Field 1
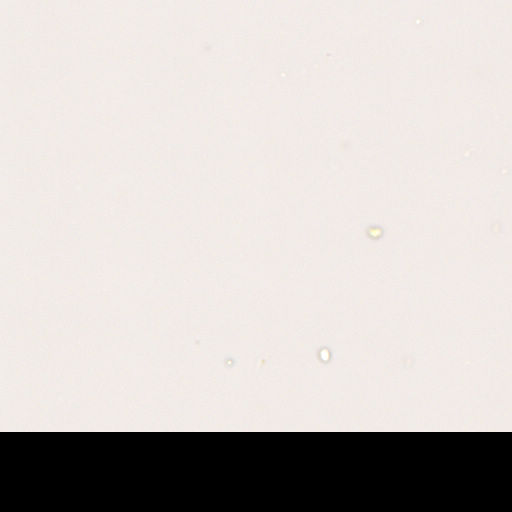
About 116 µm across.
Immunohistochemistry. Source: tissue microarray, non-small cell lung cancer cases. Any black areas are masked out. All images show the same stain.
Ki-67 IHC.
{"tissue": "background"}
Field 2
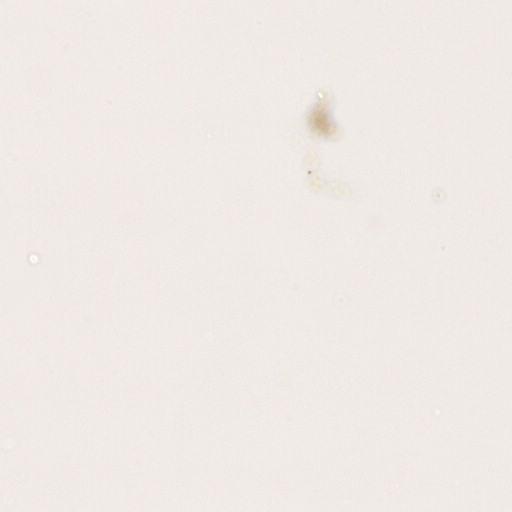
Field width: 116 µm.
{"tissue": "background"}
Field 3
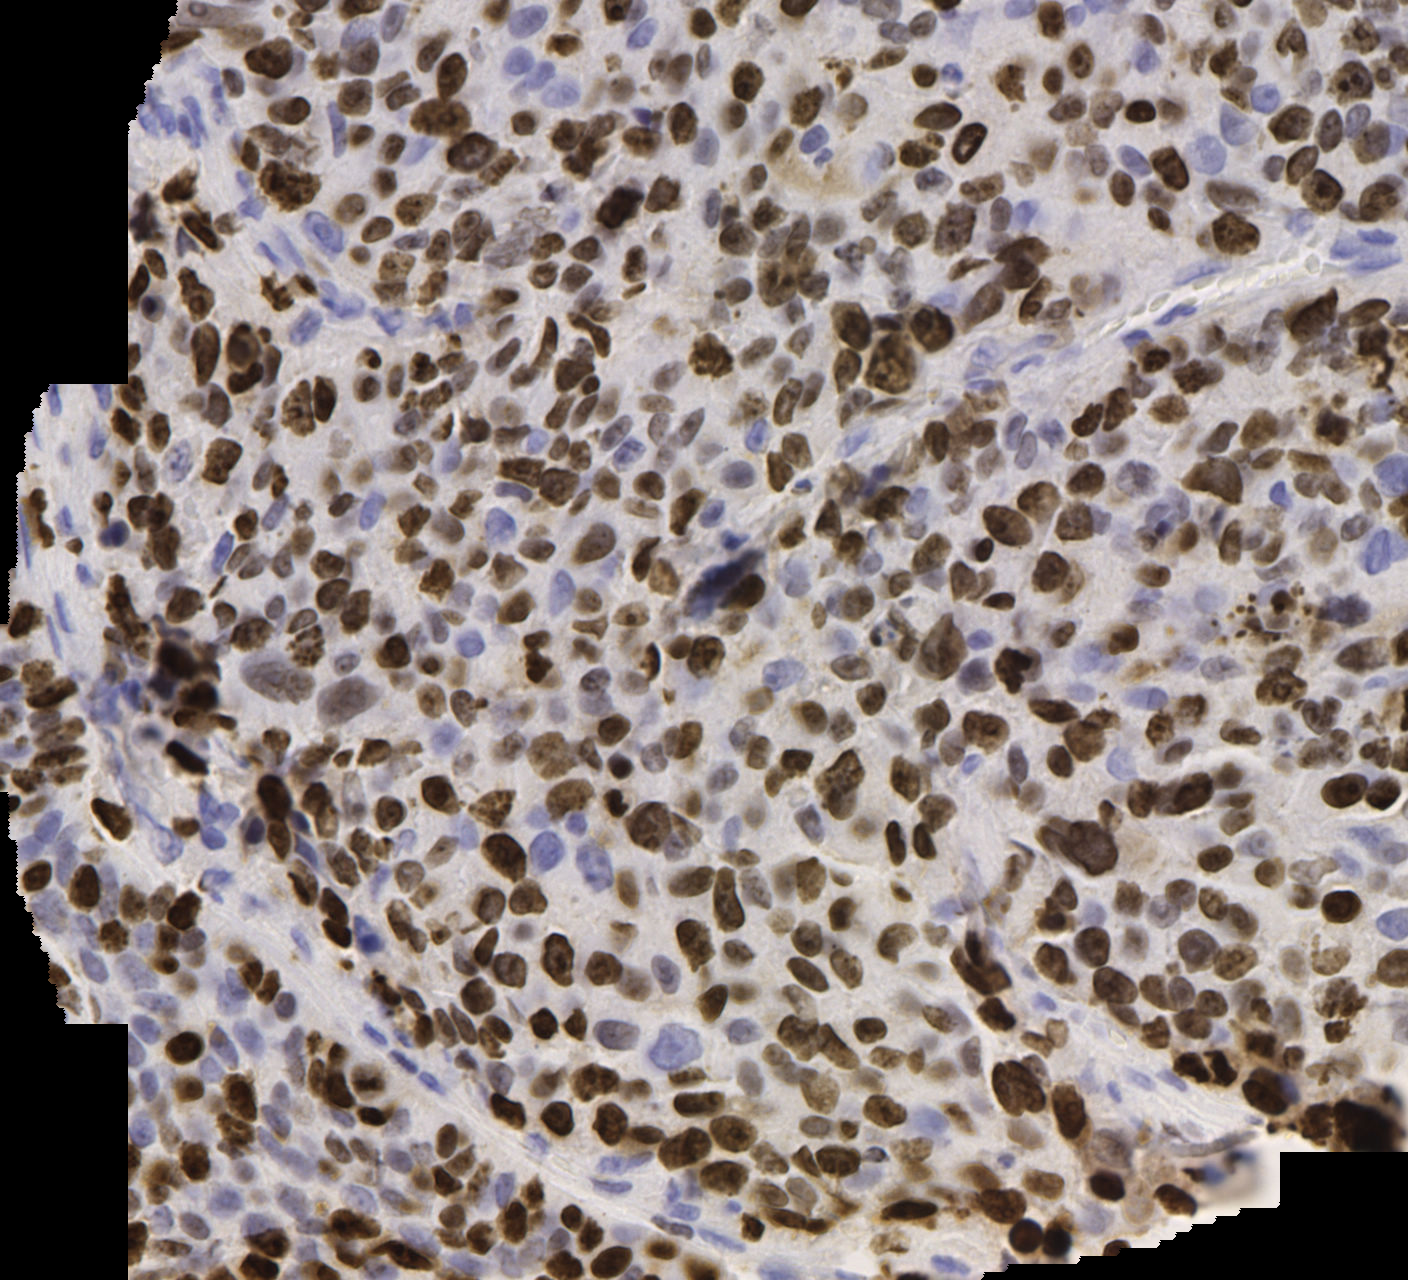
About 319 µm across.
{"tissue": "tumor"}